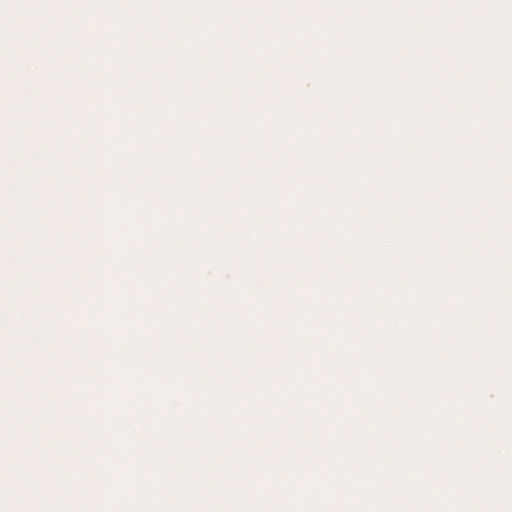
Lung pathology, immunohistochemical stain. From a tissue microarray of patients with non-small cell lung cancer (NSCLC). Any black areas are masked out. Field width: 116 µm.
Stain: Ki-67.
Background.